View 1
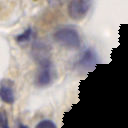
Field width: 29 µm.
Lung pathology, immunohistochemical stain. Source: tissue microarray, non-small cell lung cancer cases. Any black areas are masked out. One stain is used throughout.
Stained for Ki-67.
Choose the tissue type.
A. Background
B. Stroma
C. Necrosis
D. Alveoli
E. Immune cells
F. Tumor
D. Alveoli
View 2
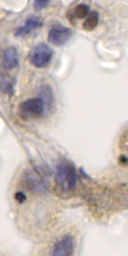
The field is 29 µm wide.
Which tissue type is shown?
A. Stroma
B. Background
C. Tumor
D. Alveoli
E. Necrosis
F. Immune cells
D. Alveoli